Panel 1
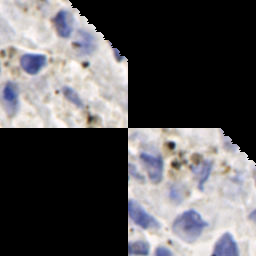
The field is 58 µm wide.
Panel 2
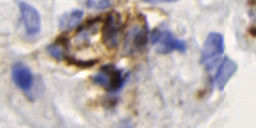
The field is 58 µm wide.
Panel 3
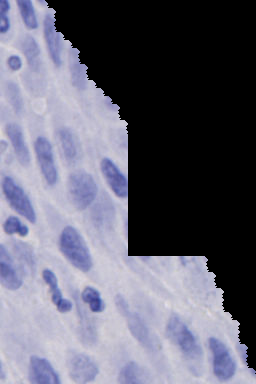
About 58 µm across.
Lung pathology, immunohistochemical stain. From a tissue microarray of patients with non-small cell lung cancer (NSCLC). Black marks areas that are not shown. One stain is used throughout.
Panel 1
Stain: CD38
Tissue: alveoli
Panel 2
Tissue: alveoli
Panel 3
Tissue: tumor